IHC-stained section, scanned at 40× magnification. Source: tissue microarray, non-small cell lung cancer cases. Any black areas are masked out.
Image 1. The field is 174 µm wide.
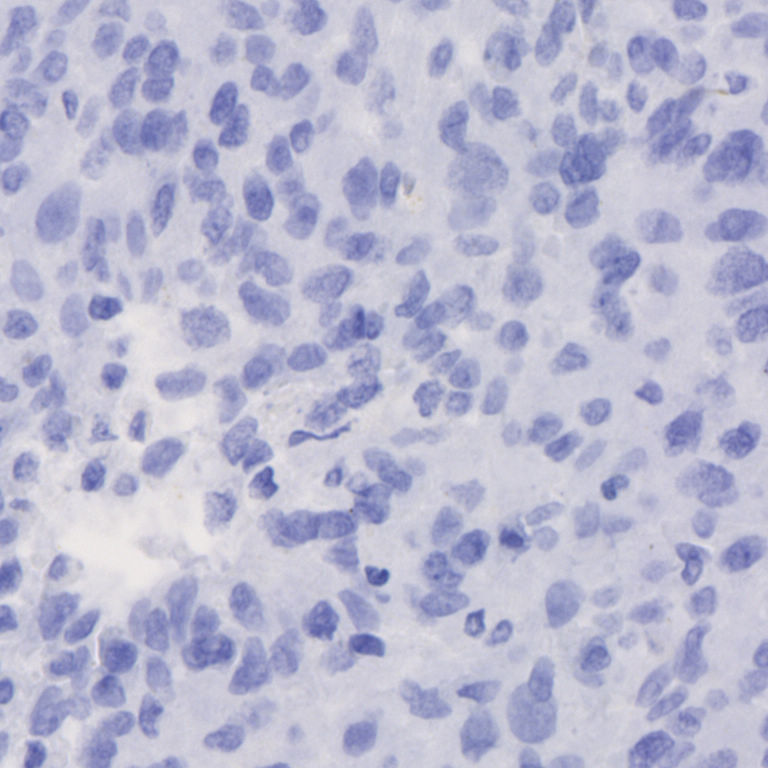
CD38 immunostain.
Tumor tissue.
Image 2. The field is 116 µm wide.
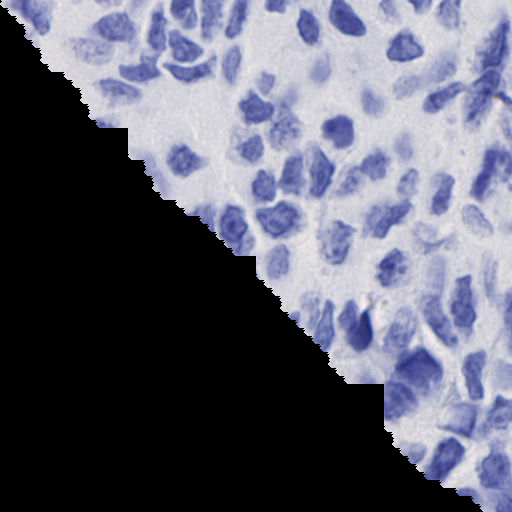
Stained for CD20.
The field consists mainly of tumor tissue.